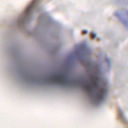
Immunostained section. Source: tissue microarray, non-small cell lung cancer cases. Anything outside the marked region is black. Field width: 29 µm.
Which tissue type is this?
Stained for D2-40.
Alveoli.